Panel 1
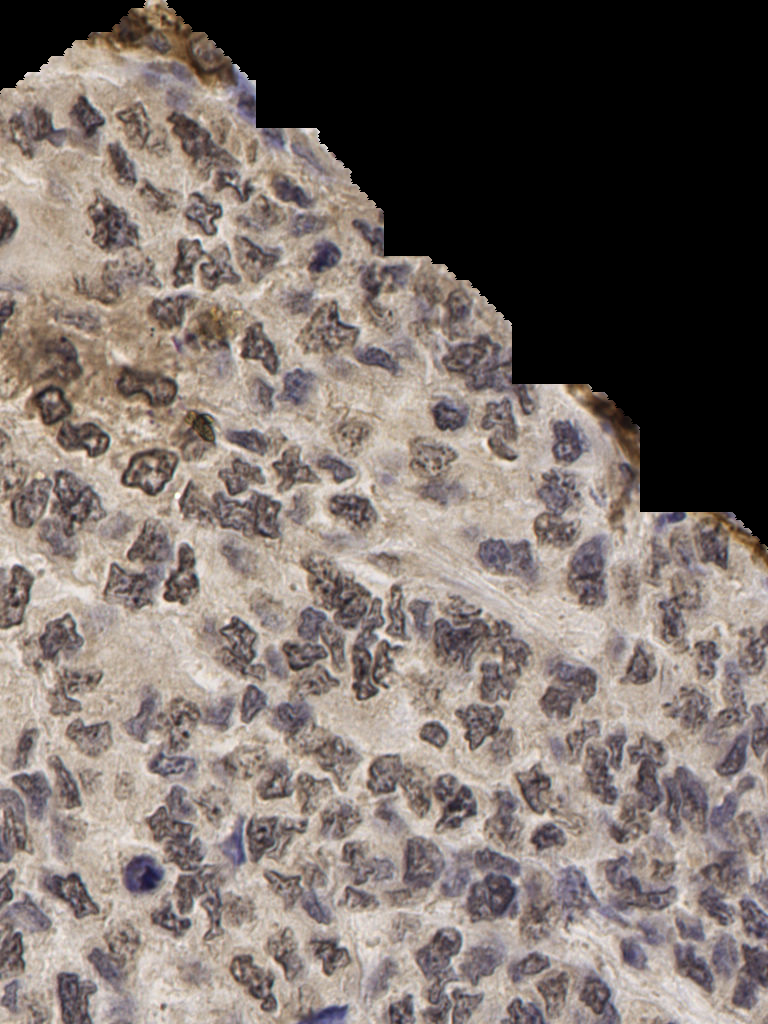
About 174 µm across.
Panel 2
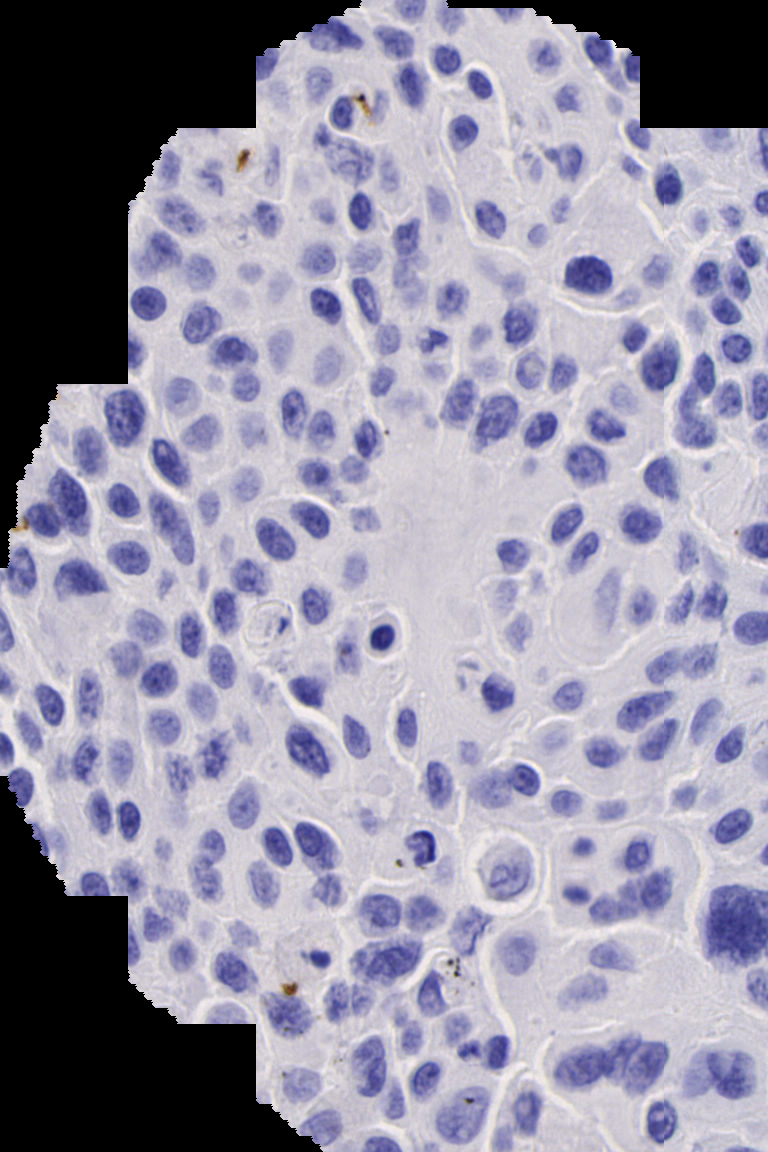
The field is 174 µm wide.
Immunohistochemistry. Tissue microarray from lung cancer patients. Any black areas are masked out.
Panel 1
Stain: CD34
Tissue: tumor
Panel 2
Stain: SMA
Tissue: tumor